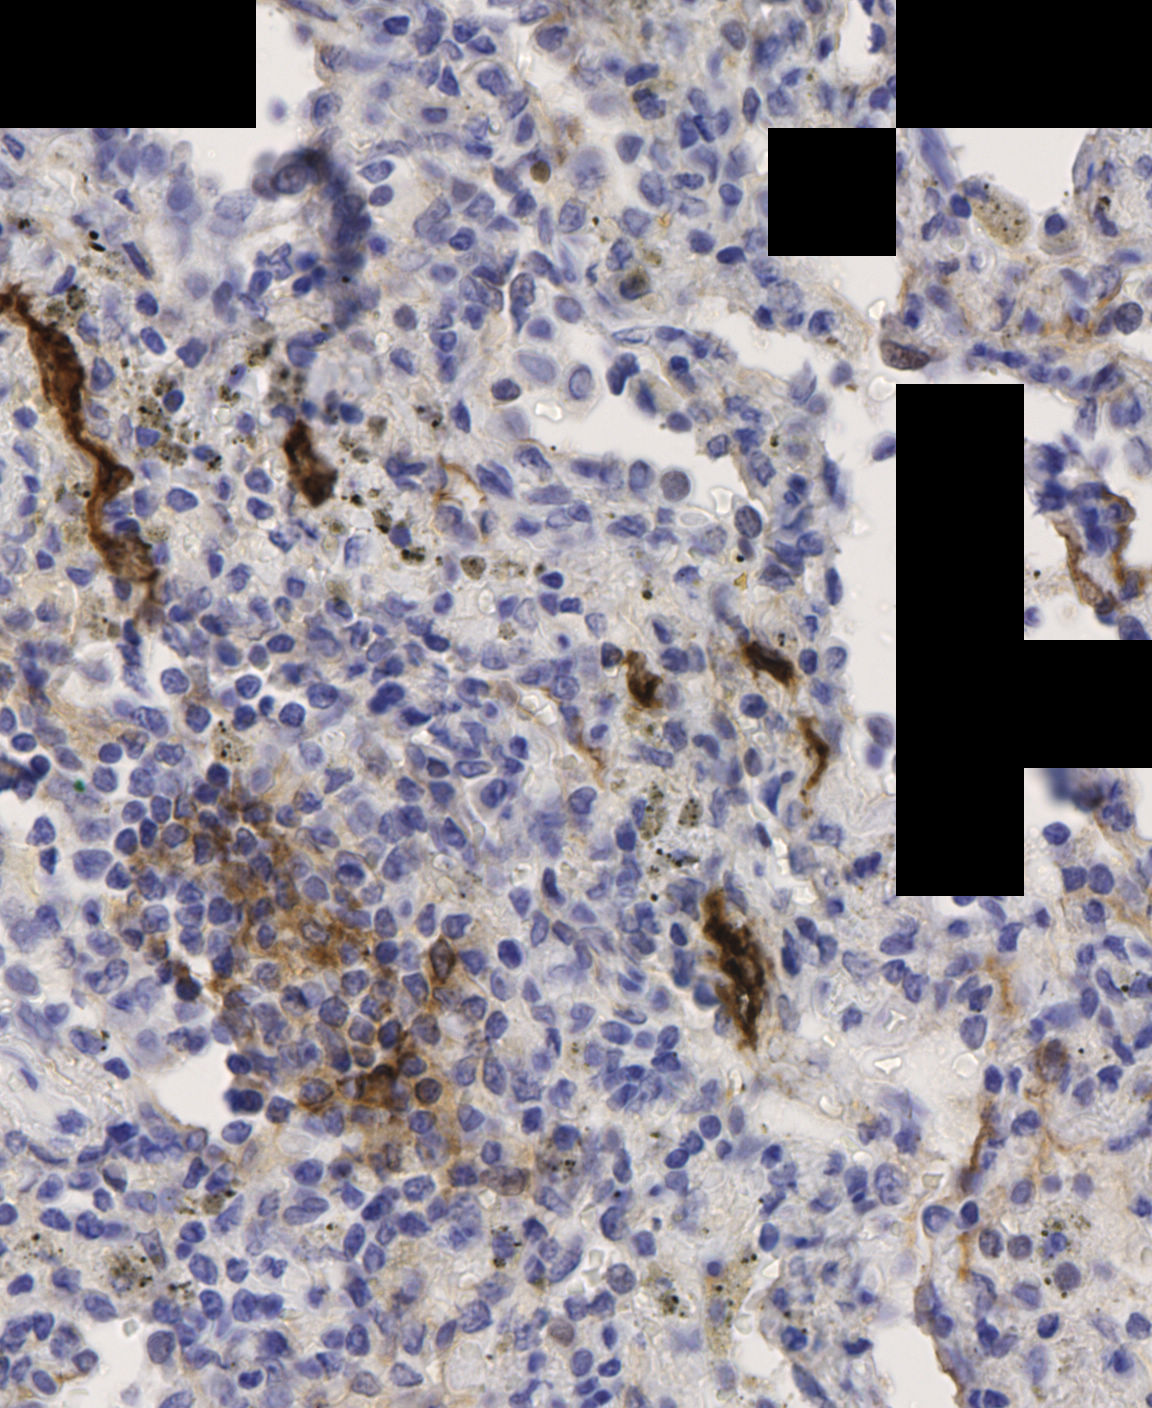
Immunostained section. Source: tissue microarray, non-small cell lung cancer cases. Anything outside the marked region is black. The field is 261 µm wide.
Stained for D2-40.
{"tissue": "alveoli"}